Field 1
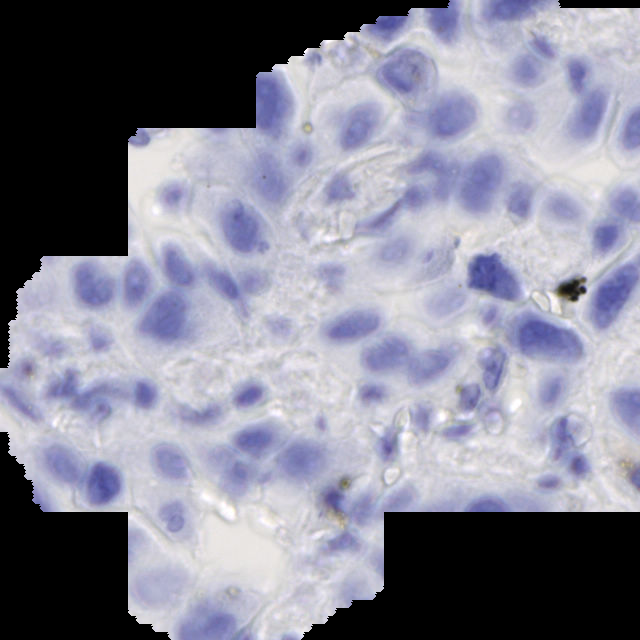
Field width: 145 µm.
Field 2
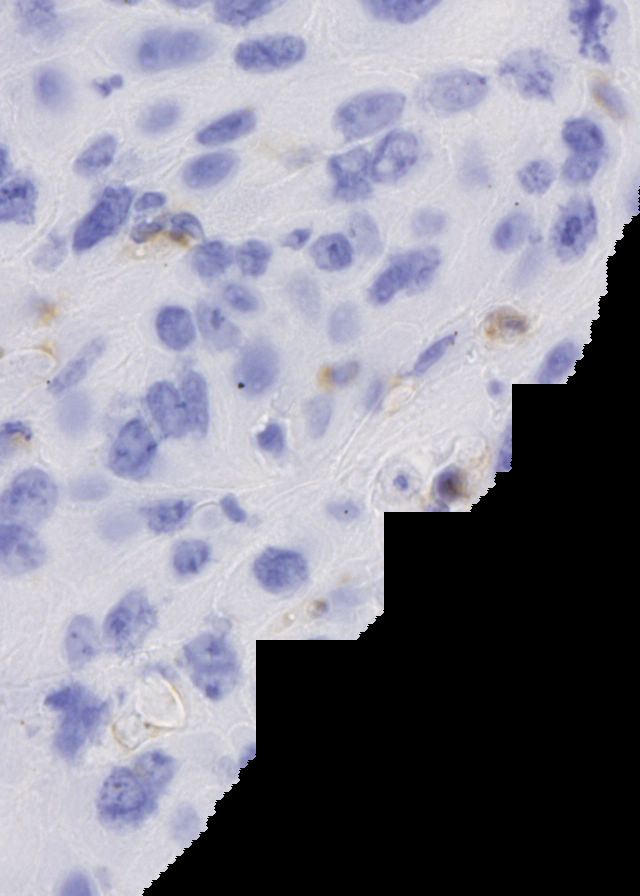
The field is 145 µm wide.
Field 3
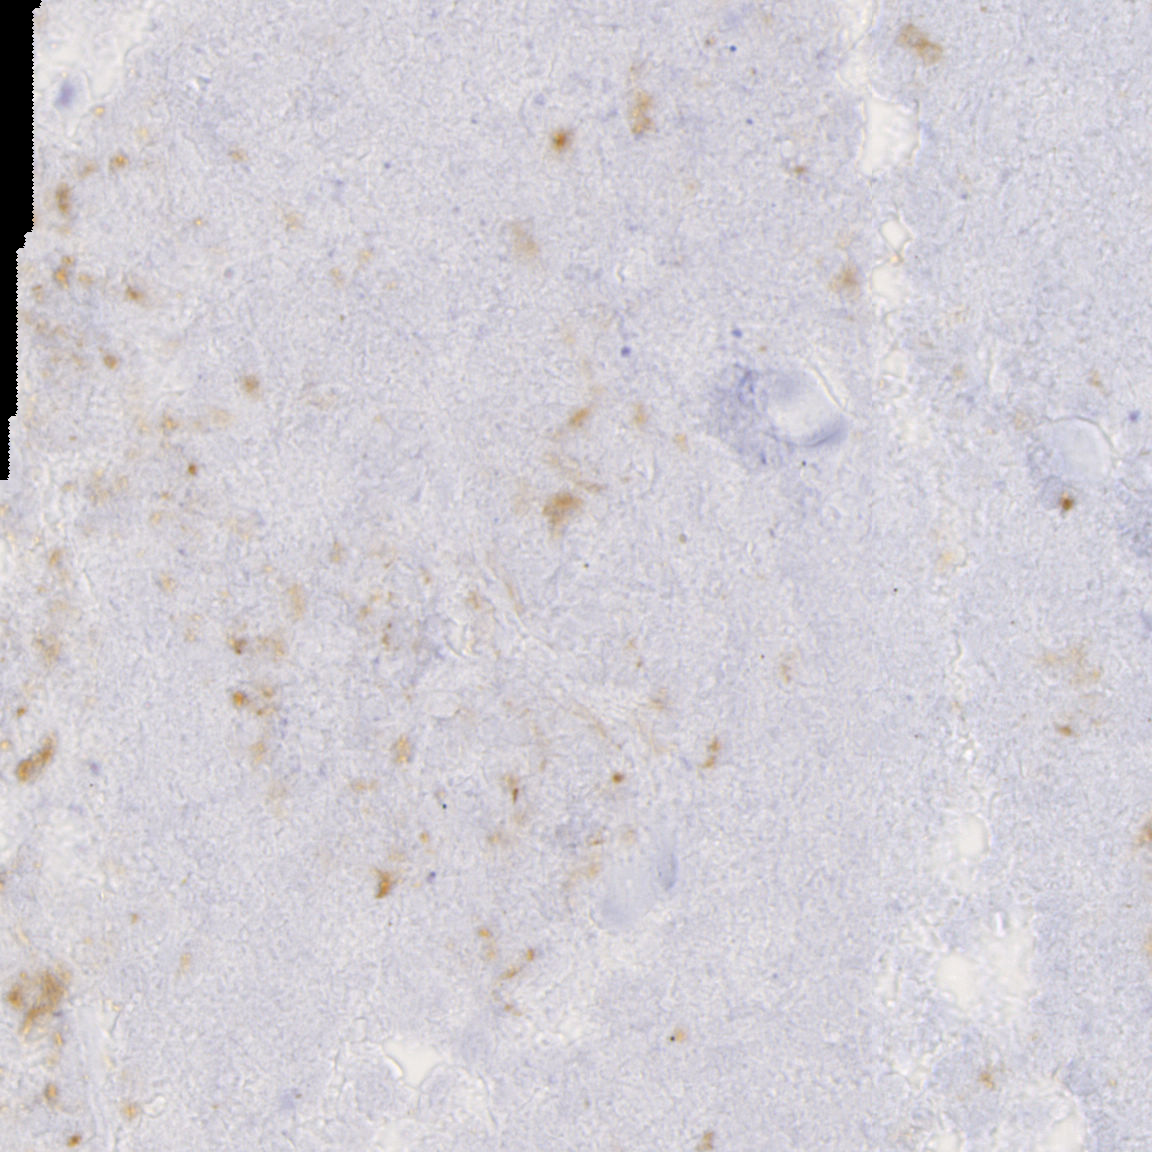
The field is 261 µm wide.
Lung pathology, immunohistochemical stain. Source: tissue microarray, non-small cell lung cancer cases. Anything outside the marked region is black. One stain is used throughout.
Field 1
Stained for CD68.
The region was marked as tumor.
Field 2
Predominantly tumor.
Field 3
The field consists mainly of necrotic tissue.